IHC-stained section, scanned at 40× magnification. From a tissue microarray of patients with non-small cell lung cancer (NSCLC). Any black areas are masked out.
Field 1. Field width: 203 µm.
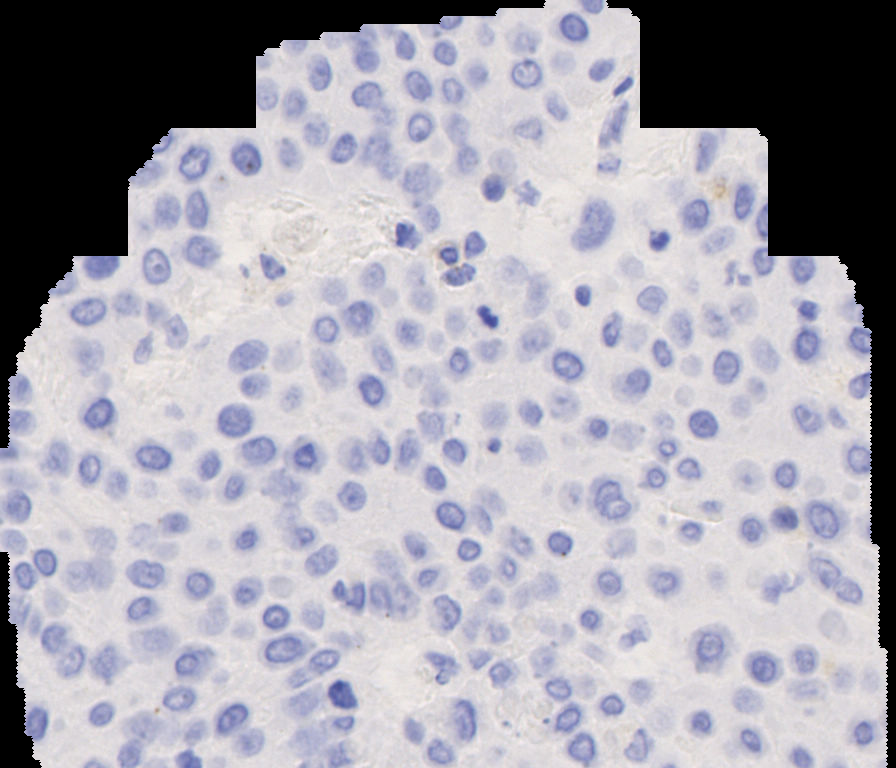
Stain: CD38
Tissue: tumor
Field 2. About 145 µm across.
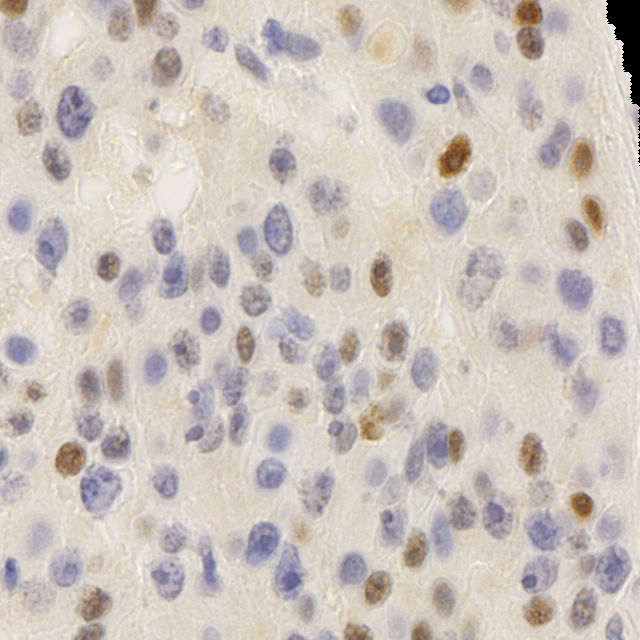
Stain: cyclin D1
Tissue: tumor